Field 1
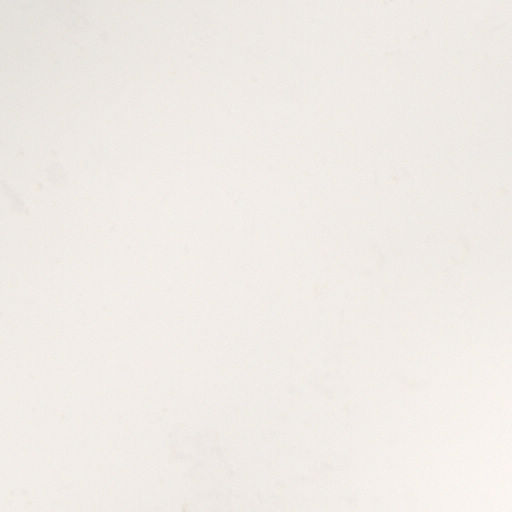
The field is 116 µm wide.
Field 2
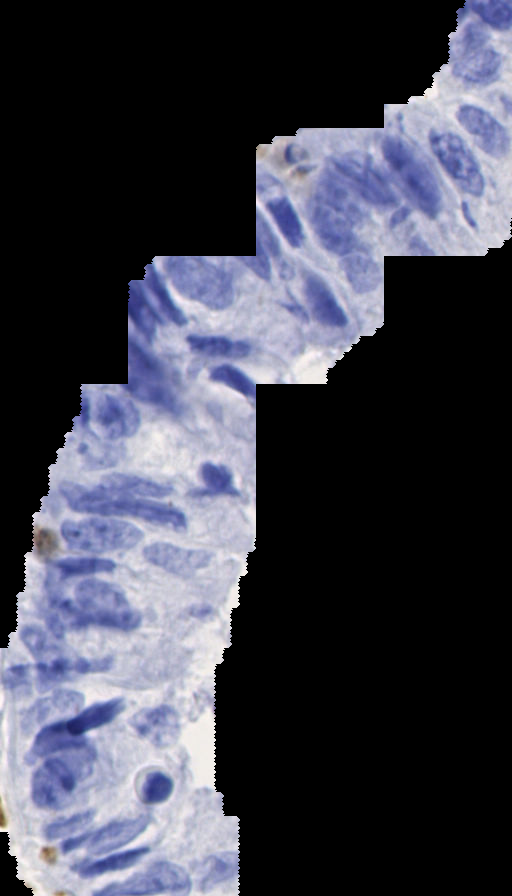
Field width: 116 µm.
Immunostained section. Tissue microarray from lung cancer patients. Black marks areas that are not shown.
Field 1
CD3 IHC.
{"tissue": "background"}
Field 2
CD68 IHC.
{"tissue": "tumor"}